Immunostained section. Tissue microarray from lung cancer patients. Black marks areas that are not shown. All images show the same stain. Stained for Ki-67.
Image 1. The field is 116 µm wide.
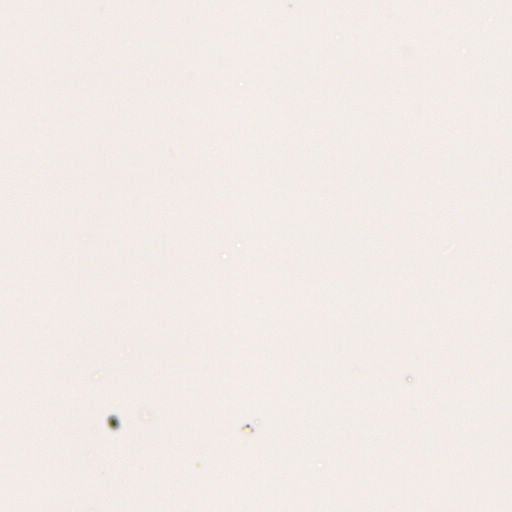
Tissue type: background.
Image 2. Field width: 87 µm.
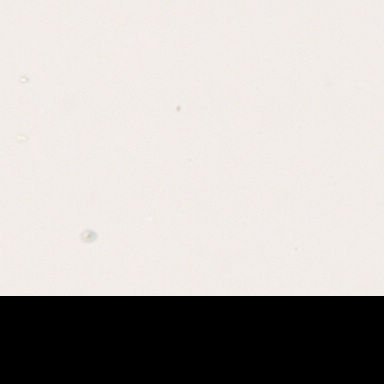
Tissue type: background.